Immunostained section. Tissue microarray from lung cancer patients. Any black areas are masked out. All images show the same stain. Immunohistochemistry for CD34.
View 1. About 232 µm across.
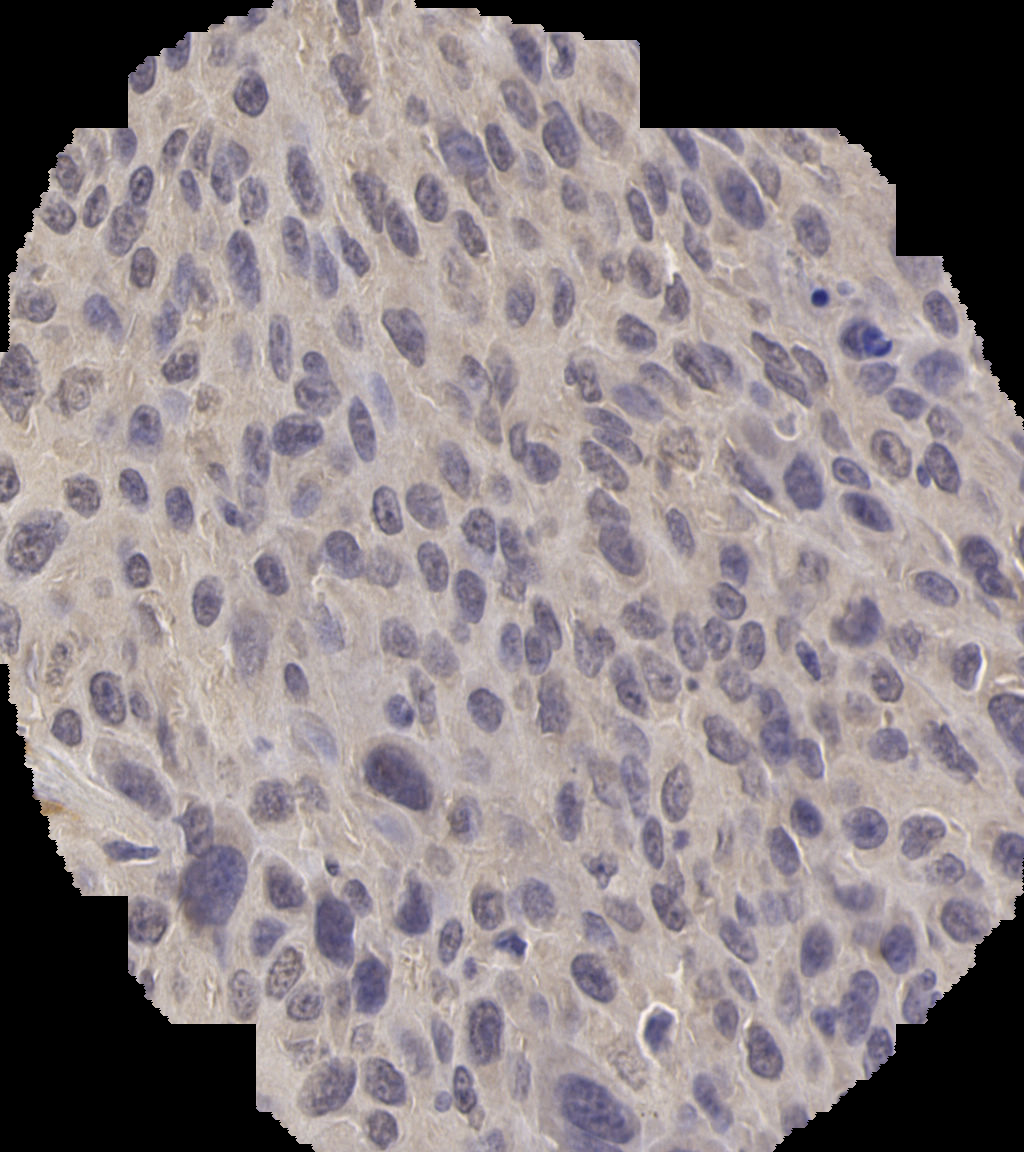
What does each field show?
Tumor tissue.
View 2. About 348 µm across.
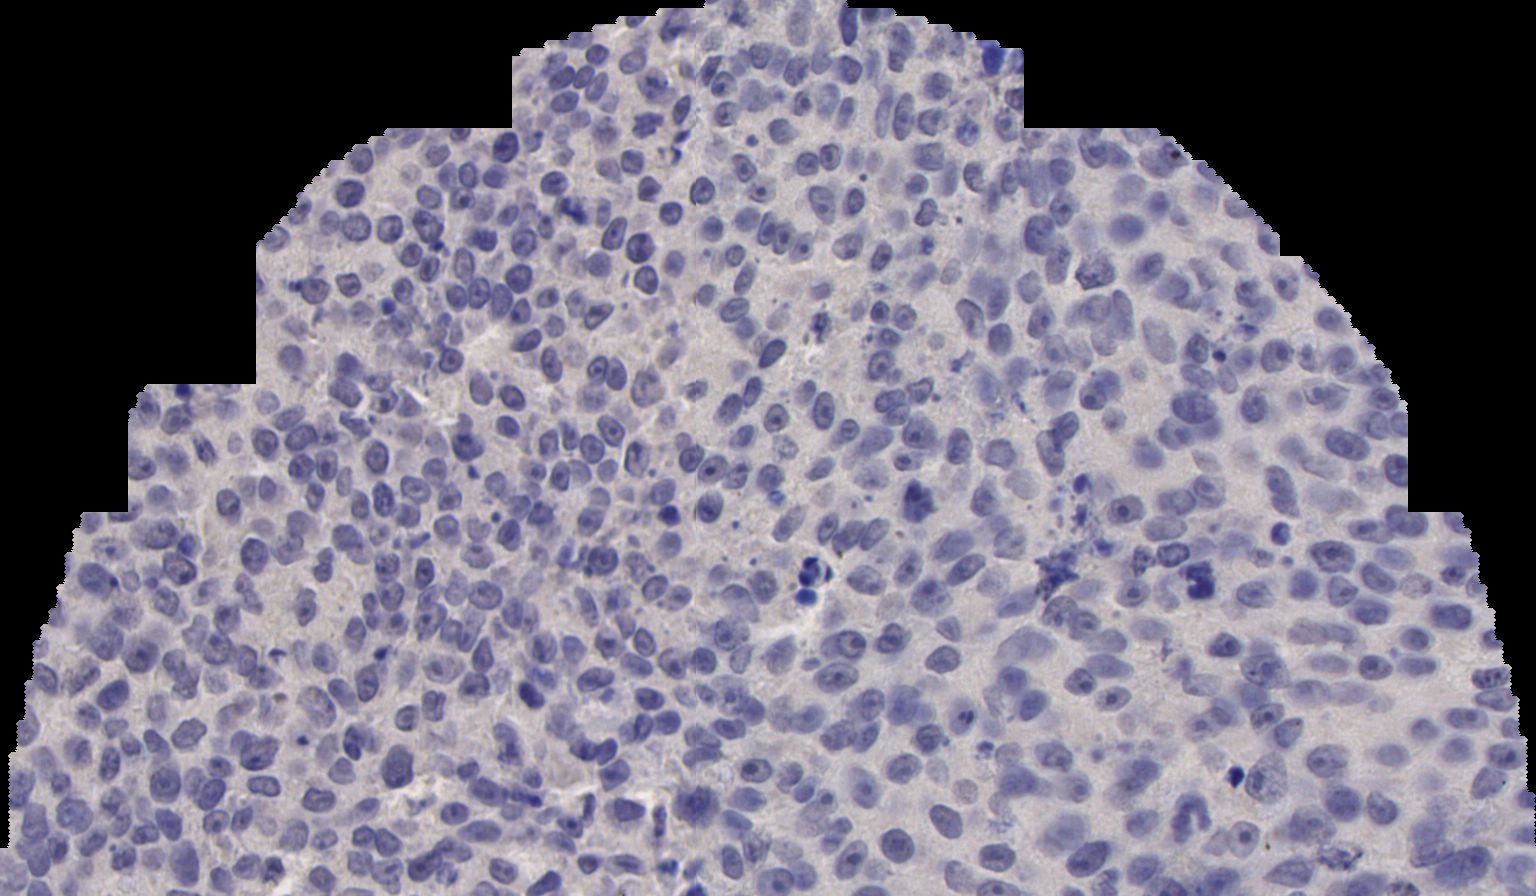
Tumor tissue.